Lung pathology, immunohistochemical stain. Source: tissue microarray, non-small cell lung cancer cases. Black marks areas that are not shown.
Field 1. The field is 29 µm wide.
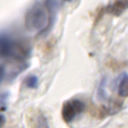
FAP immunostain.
{"tissue": "alveoli"}
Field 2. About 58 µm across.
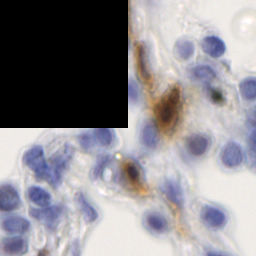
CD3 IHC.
{"tissue": "alveoli"}
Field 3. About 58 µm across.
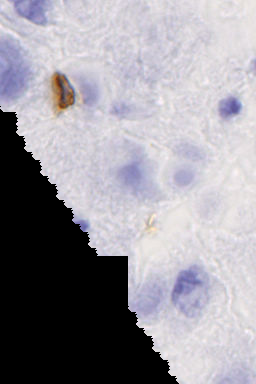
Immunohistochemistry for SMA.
{"tissue": "tumor"}